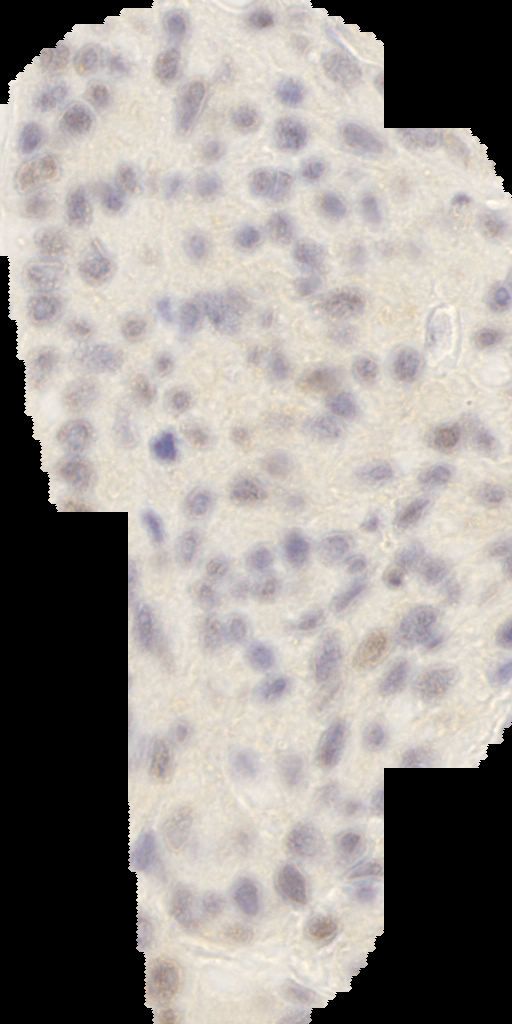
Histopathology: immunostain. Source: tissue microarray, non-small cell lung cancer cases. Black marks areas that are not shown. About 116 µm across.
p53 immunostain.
Tissue type: tumor tissue.